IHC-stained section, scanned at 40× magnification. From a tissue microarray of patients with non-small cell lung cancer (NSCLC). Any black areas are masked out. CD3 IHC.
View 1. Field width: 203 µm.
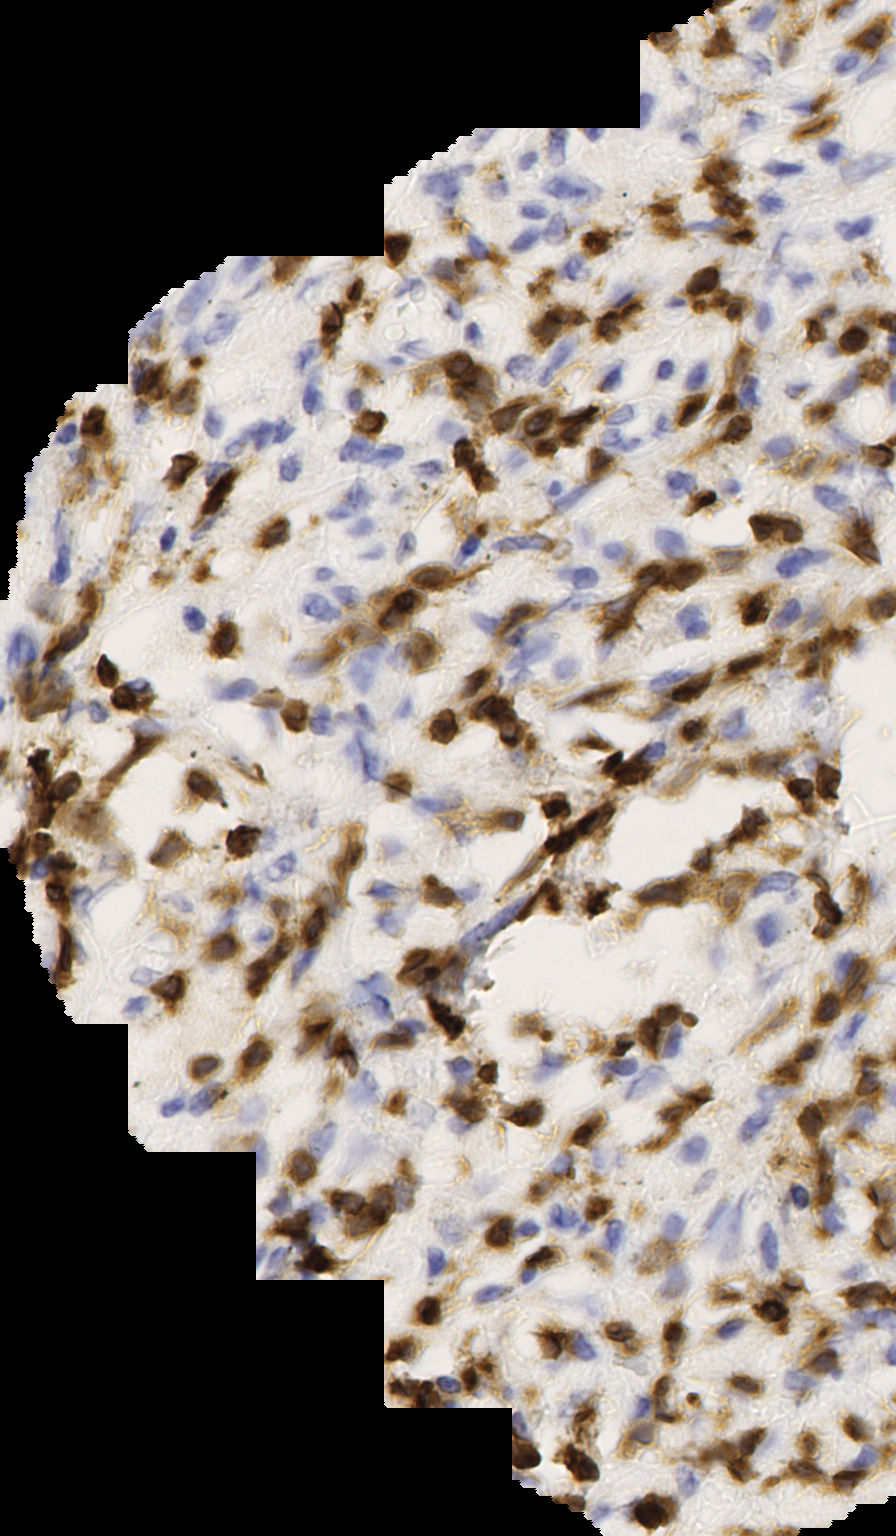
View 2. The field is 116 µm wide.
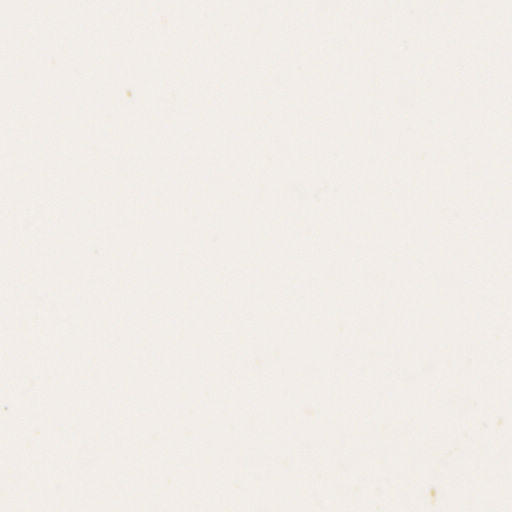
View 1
Immune cells.
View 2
Background.